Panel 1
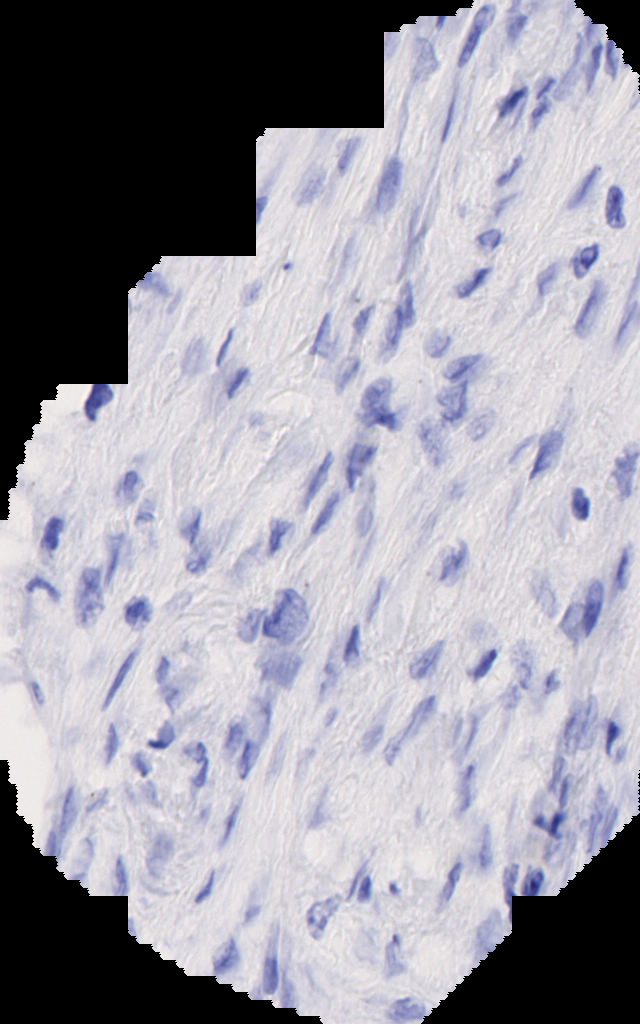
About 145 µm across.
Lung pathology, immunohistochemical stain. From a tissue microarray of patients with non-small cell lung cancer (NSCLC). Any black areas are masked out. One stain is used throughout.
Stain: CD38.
Tissue type: stromal tissue.
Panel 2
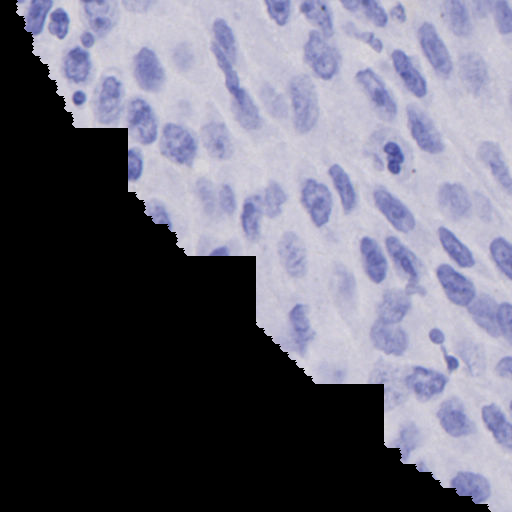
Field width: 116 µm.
The region was marked as tumor.